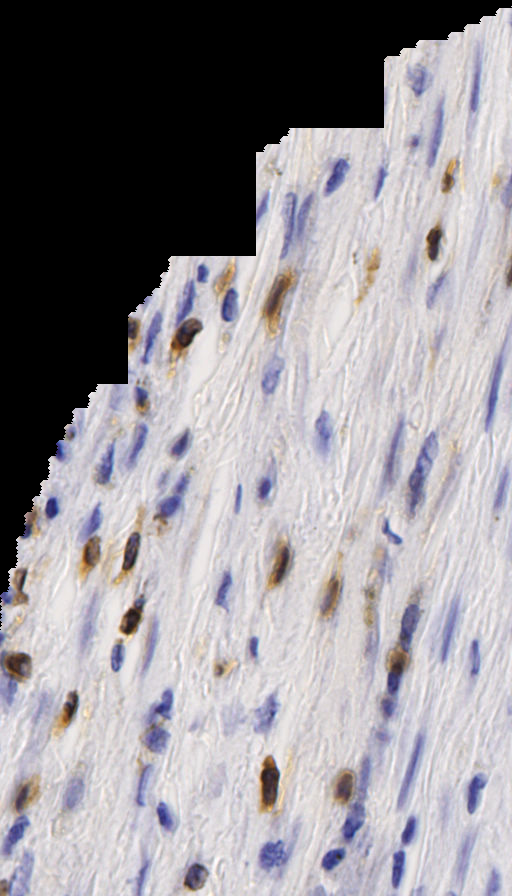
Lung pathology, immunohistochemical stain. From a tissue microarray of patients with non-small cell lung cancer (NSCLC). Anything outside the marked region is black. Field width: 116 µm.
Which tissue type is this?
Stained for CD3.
Stromal tissue.